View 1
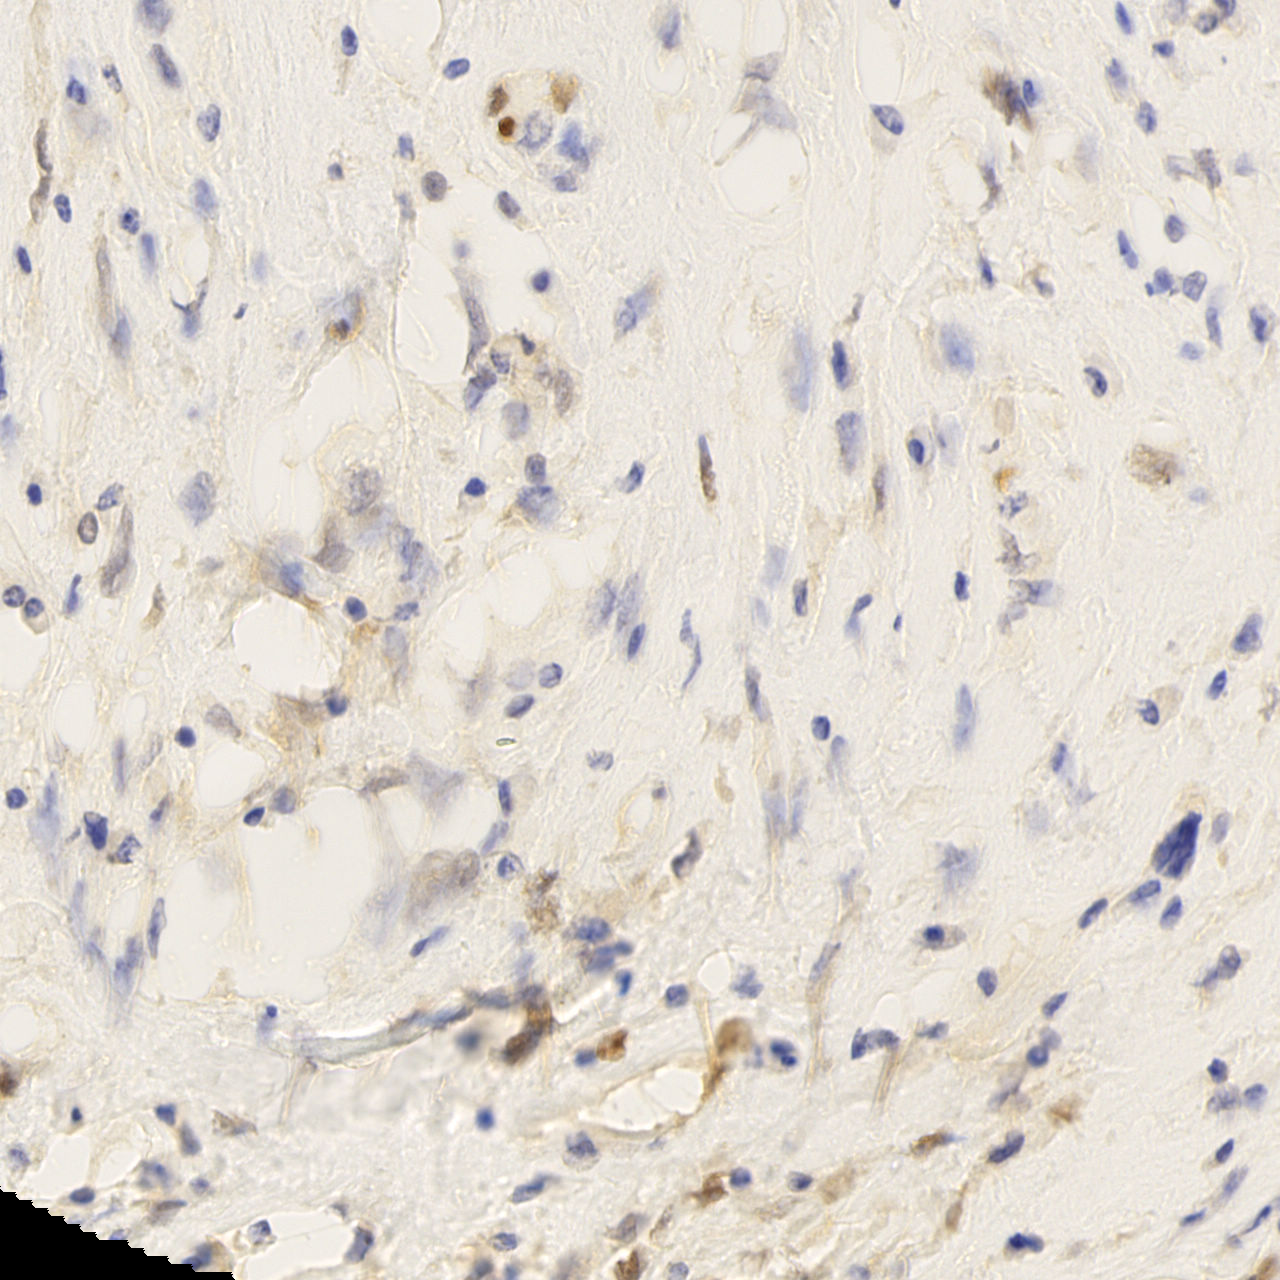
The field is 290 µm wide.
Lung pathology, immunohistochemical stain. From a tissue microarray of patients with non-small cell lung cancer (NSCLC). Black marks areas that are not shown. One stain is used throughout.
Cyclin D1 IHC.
The region was marked as stroma.
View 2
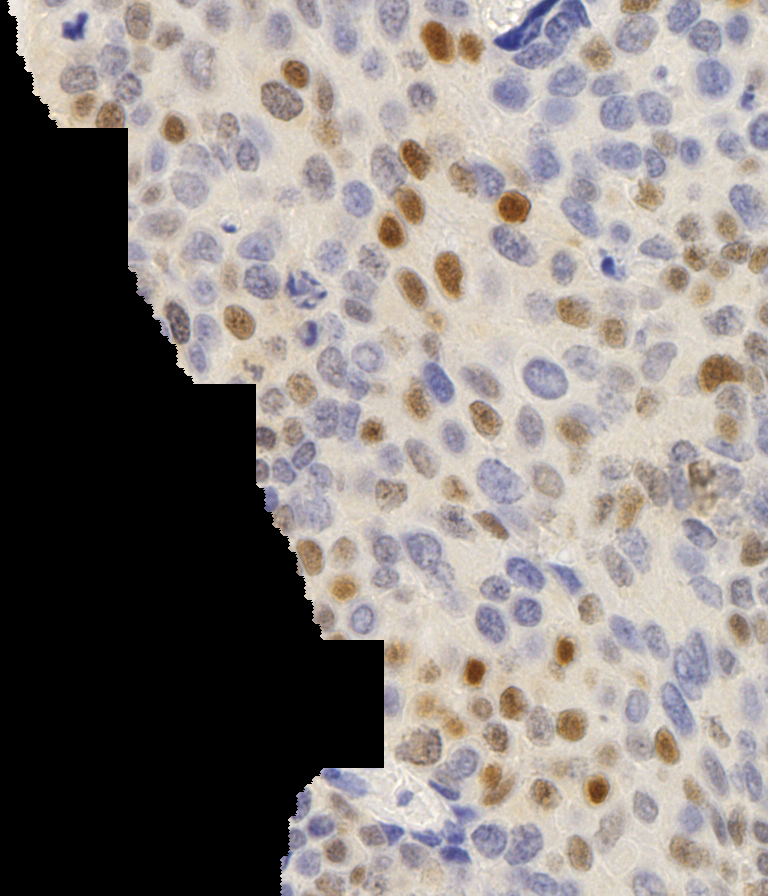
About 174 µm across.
The field consists mainly of tumor cells.
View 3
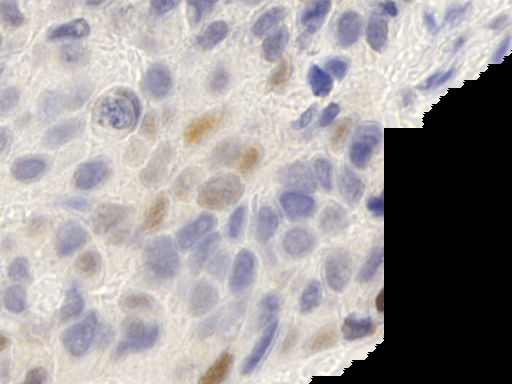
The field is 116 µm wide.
Predominantly tumor cells.